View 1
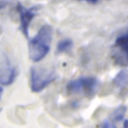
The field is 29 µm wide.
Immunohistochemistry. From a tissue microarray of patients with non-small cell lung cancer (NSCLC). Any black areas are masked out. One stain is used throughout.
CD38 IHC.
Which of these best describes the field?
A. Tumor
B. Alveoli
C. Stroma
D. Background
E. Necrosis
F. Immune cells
B. Alveoli
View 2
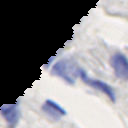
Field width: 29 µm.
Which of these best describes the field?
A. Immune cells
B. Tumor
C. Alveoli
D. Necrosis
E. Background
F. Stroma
C. Alveoli